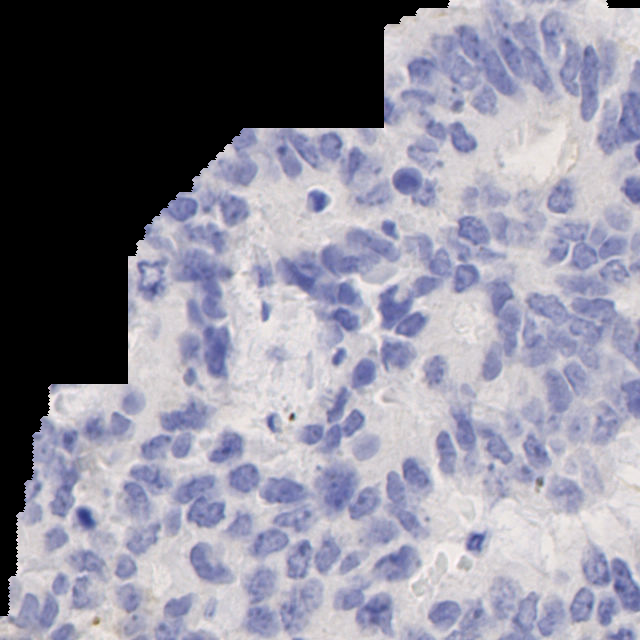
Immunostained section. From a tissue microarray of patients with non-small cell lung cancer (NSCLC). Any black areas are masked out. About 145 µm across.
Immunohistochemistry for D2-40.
This field shows tumor cells.